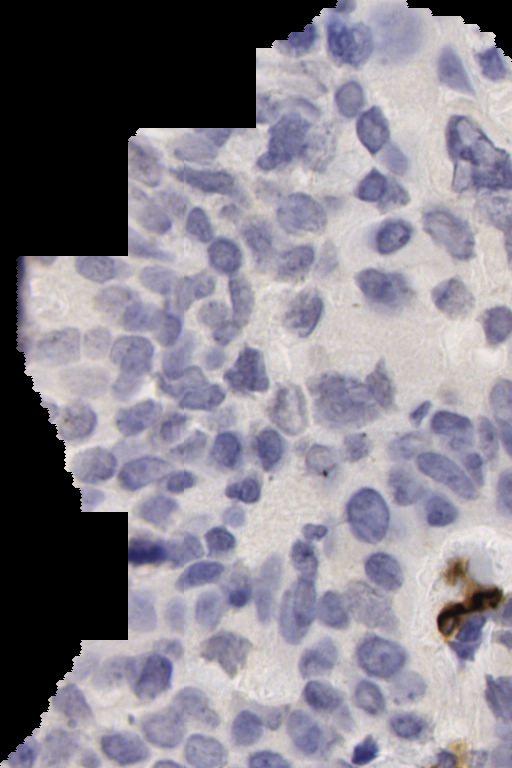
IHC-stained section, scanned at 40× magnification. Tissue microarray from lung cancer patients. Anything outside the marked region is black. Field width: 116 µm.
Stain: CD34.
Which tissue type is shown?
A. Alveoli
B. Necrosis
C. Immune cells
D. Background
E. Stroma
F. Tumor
F. Tumor